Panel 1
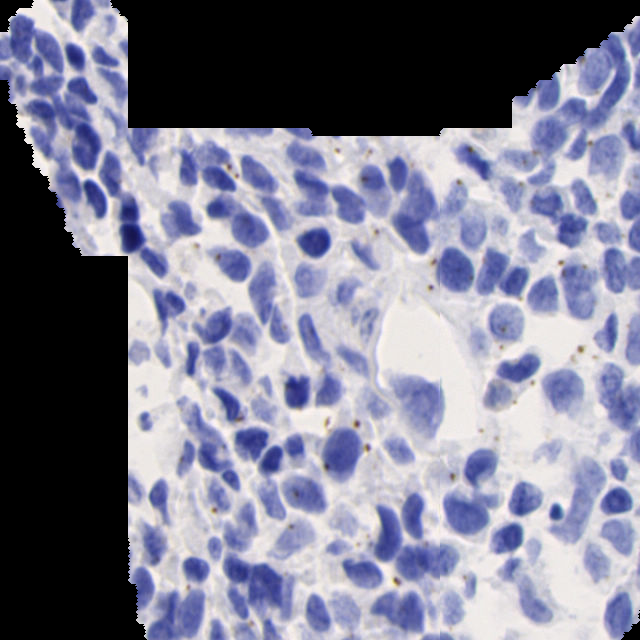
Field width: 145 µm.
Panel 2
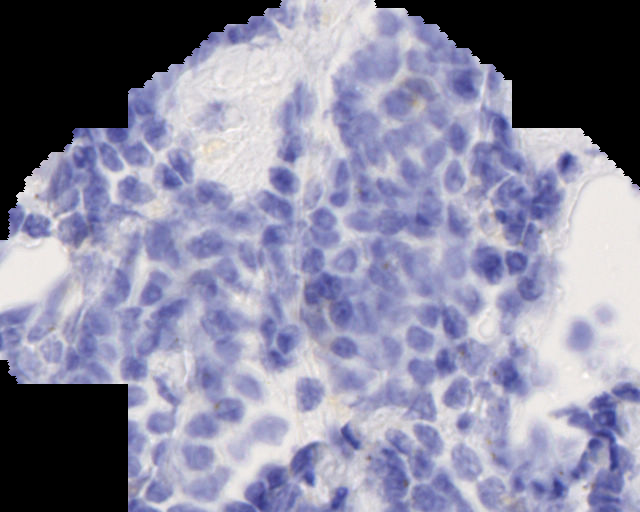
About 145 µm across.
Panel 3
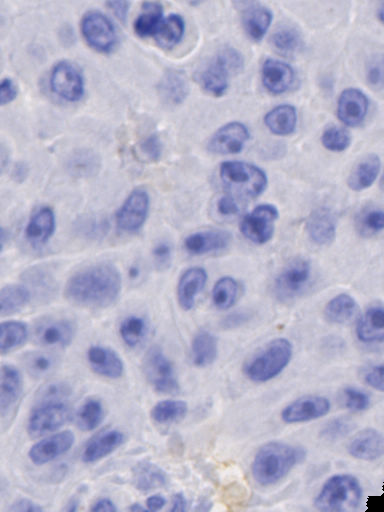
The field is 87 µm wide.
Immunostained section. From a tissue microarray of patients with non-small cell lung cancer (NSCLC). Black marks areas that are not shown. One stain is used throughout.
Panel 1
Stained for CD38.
{"tissue": "tumor"}
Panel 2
{"tissue": "immune cells"}
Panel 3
{"tissue": "tumor"}